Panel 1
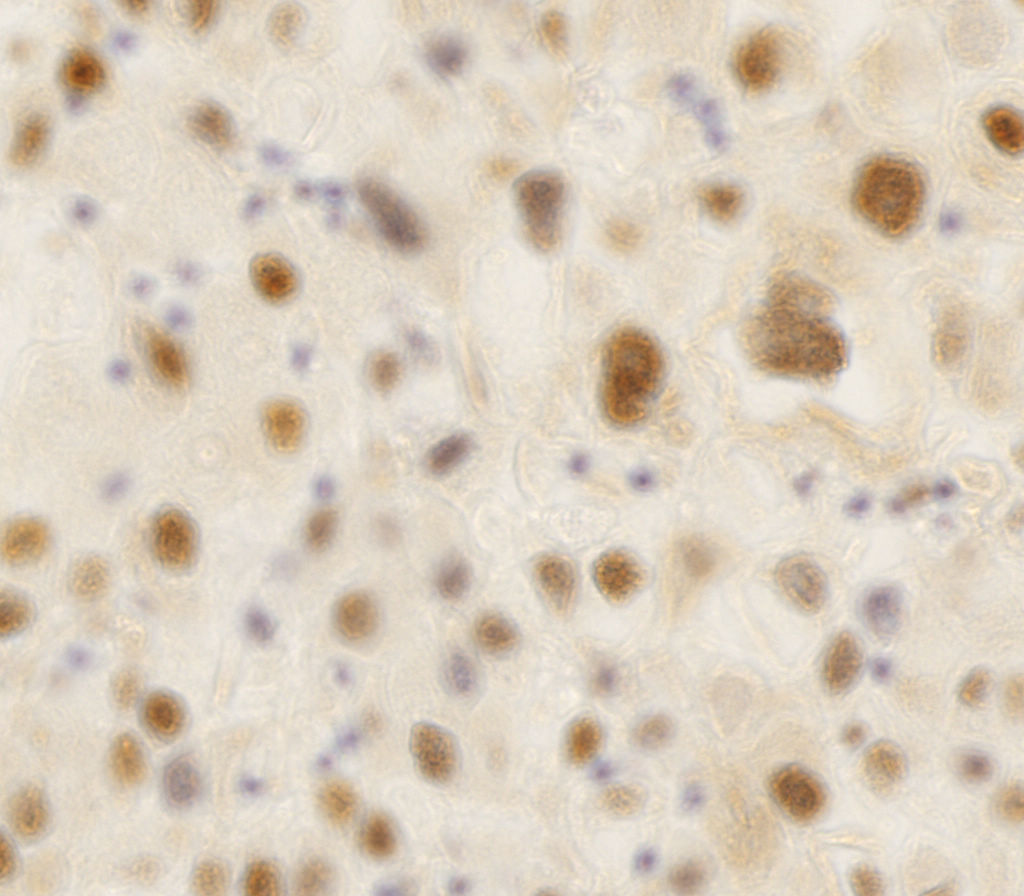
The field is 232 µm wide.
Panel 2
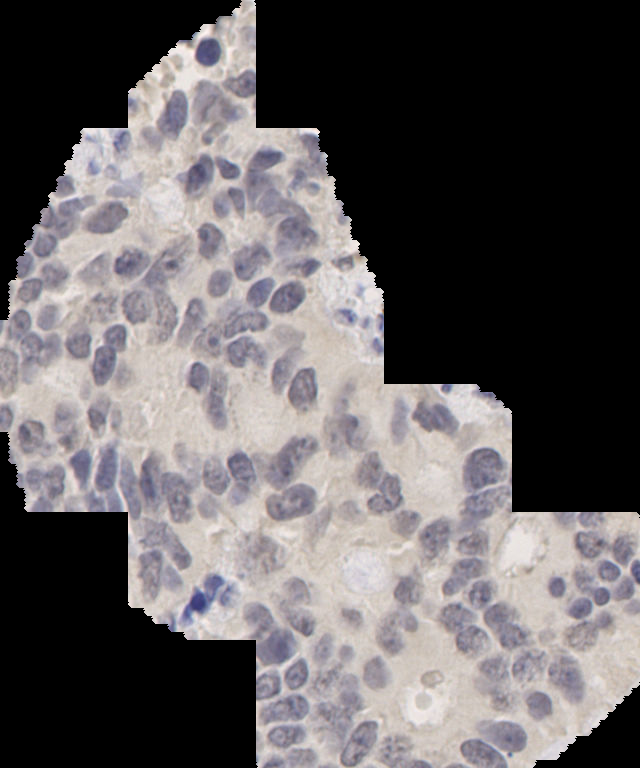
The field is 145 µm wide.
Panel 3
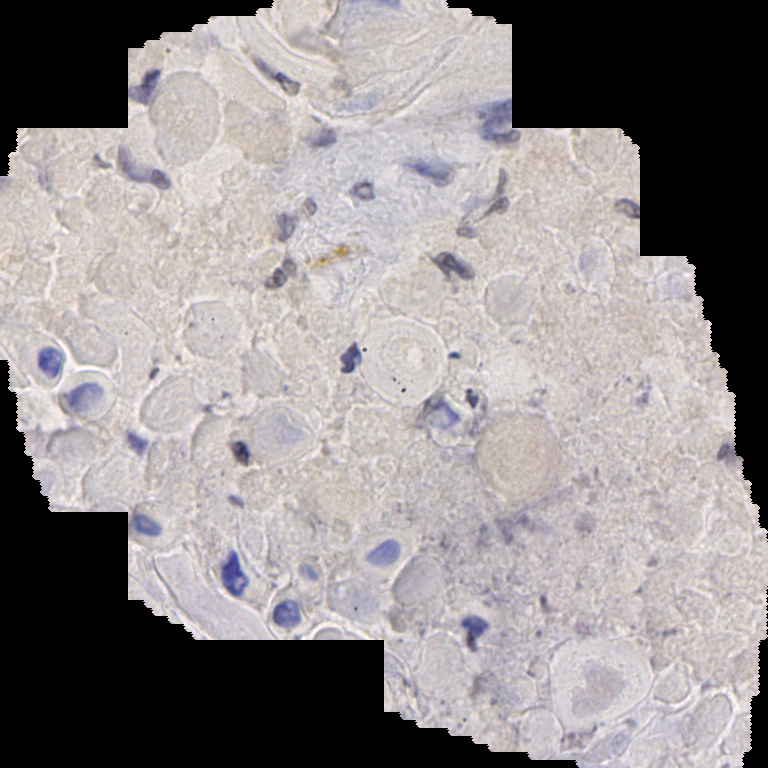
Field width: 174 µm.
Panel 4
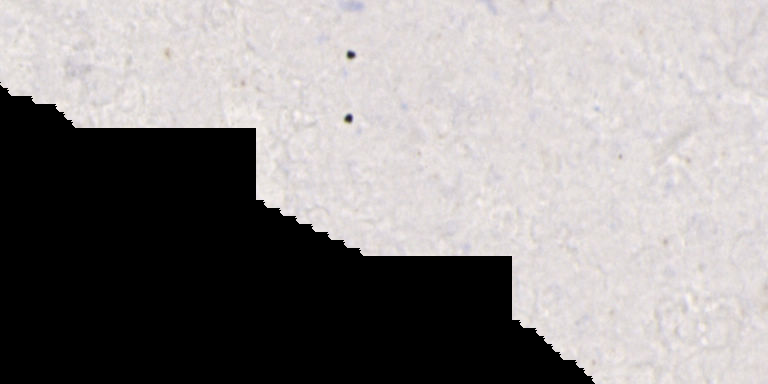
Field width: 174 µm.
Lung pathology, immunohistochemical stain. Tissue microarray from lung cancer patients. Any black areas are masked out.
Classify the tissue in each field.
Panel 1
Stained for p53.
Tumor.
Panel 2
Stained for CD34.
Tumor.
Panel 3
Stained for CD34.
Necrosis.
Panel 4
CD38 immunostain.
Necrosis.